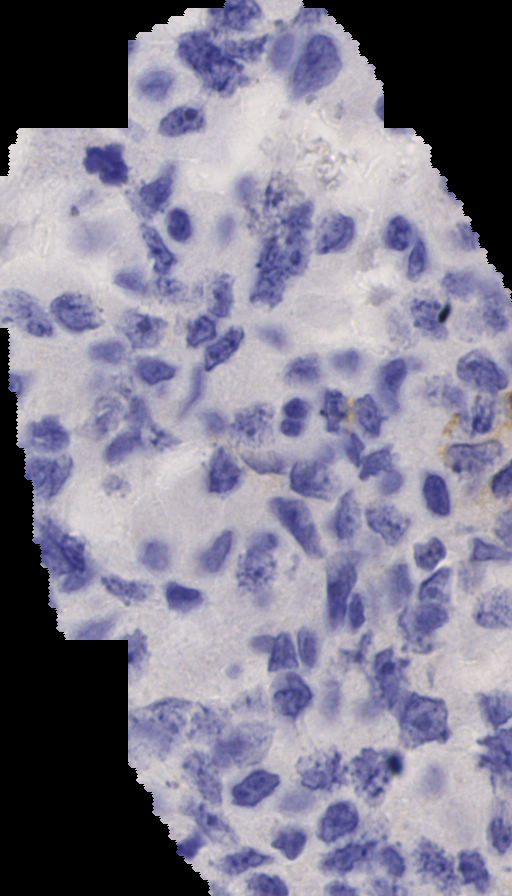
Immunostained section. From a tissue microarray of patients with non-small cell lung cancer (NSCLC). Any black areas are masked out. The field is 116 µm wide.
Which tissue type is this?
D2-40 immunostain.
Tumor tissue.